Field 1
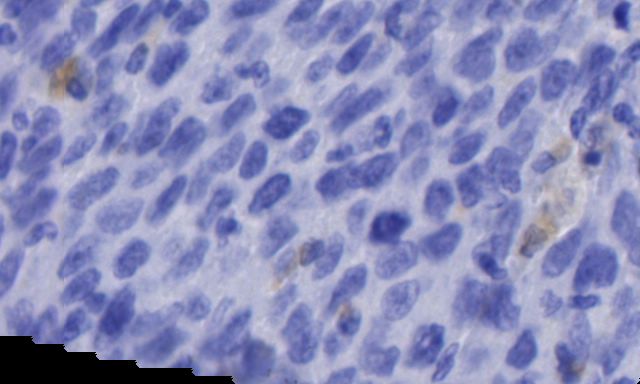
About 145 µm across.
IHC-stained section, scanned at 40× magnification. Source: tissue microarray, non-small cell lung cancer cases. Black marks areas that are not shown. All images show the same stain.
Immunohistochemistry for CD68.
Tumor.
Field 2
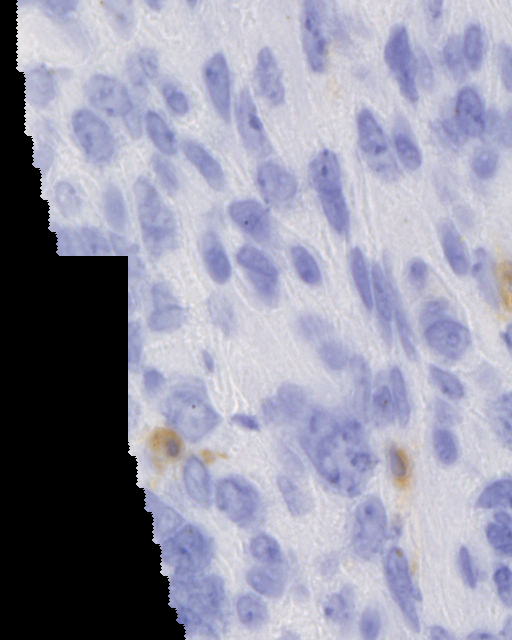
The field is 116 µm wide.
Predominantly tumor.